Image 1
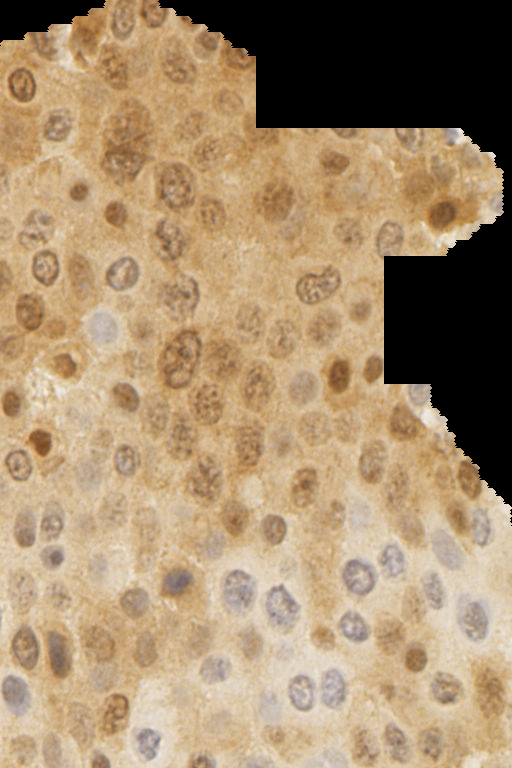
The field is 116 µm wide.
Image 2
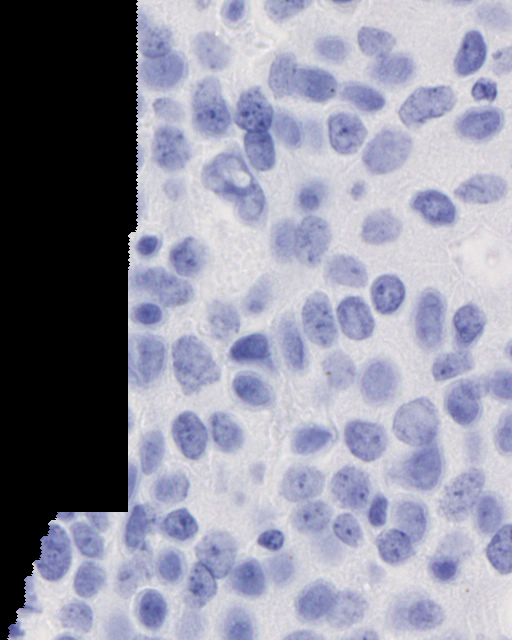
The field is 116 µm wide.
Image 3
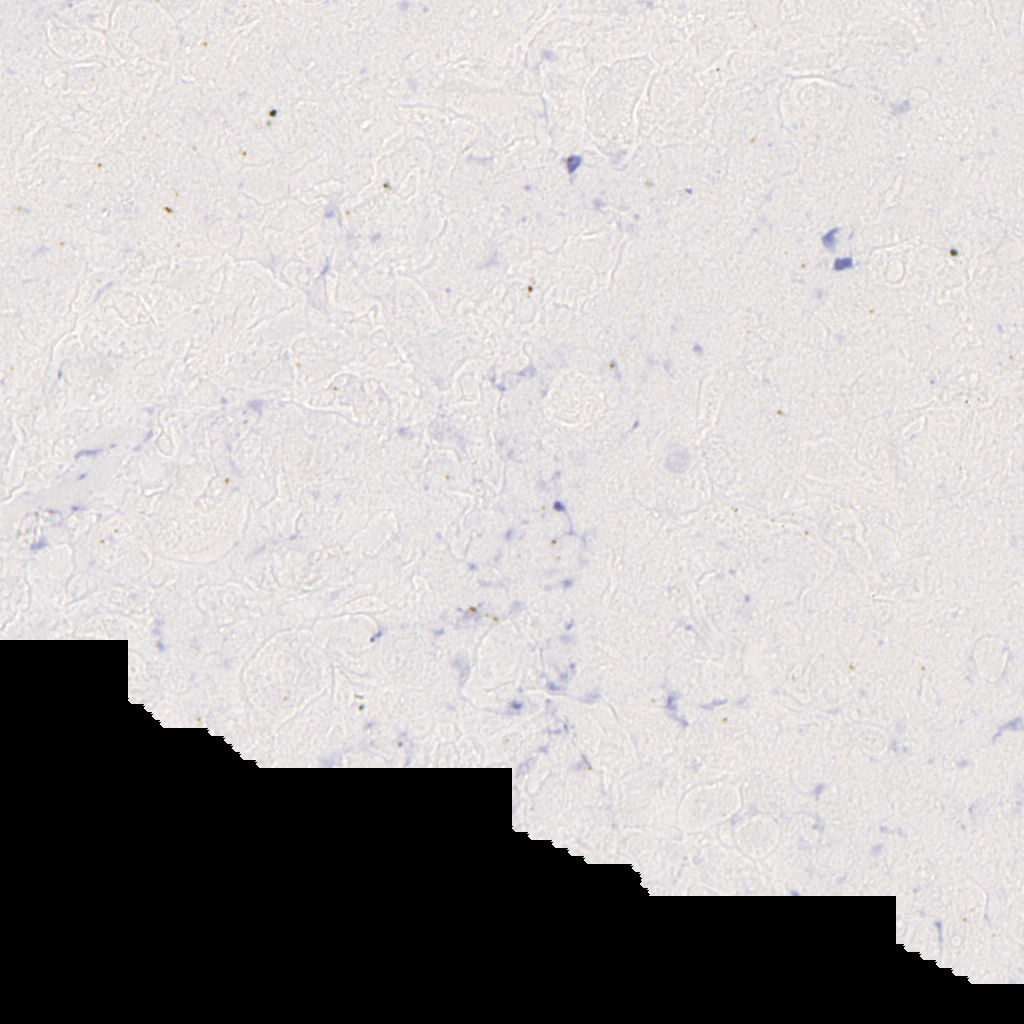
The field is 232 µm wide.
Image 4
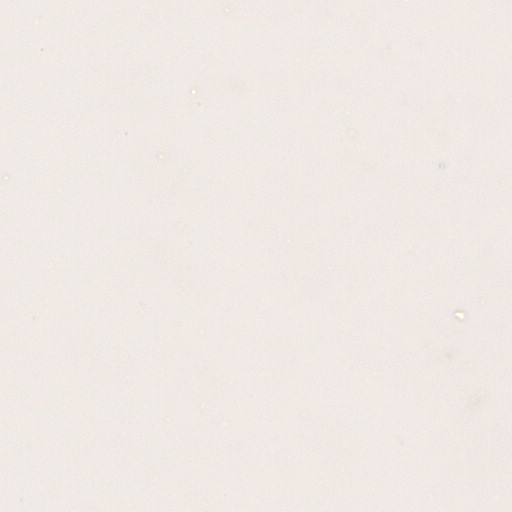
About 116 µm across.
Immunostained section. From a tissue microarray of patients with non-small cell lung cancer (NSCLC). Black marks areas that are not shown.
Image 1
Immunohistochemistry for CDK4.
{"tissue": "tumor"}
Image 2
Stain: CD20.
{"tissue": "tumor"}
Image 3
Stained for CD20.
{"tissue": "necrosis"}
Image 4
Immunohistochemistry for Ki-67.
{"tissue": "background"}